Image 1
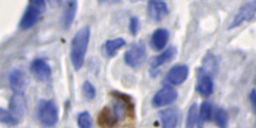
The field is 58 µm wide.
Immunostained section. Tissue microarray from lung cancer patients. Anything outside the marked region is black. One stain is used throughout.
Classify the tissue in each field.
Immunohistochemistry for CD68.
Alveolar tissue.
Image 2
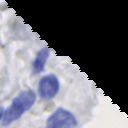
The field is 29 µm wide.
Alveolar tissue.